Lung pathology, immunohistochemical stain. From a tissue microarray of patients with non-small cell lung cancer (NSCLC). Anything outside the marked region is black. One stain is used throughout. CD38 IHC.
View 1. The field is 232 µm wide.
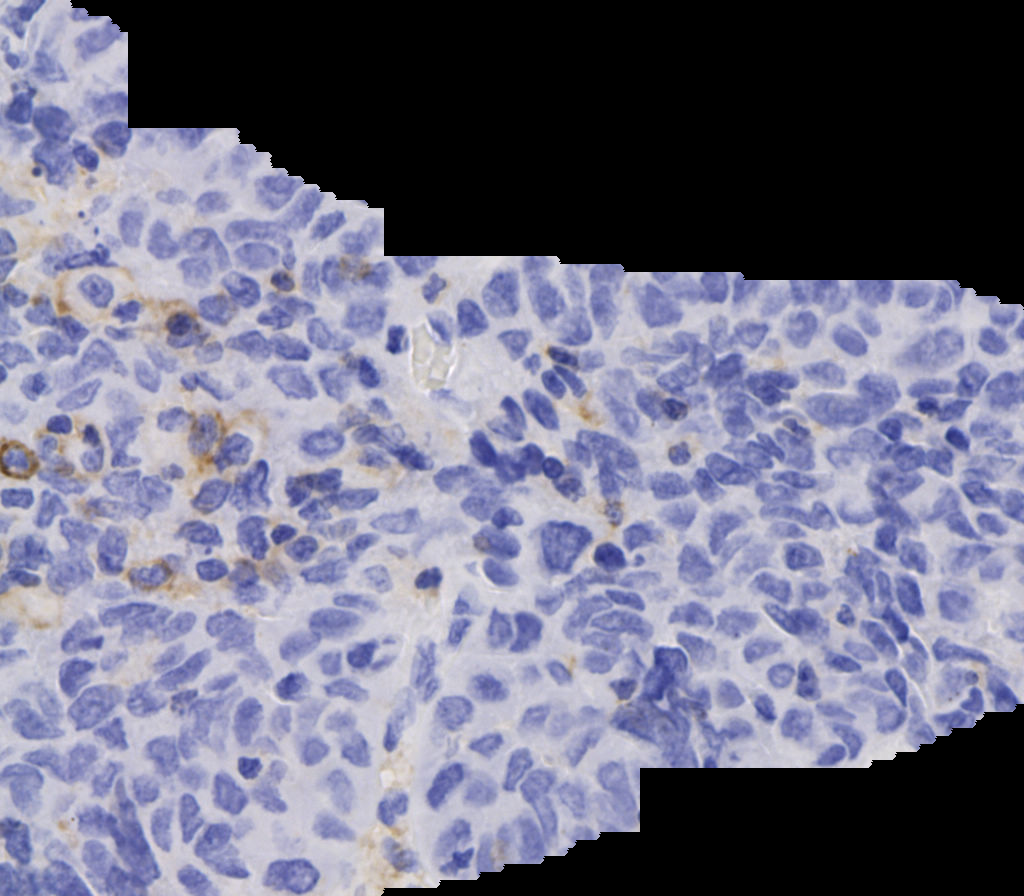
{"tissue": "tumor"}
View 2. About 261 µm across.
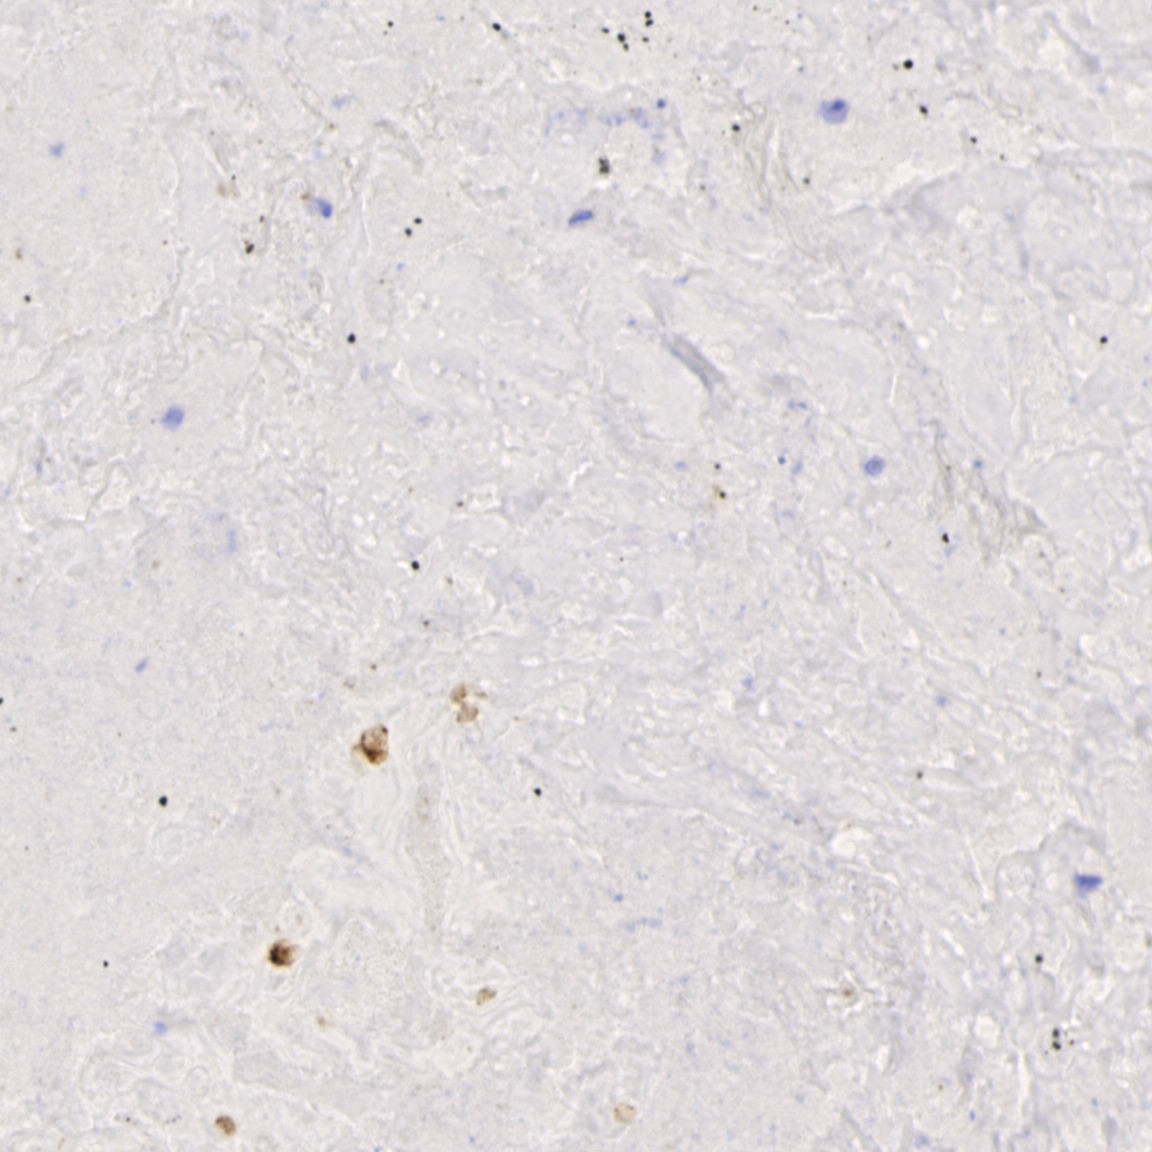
{"tissue": "necrosis"}